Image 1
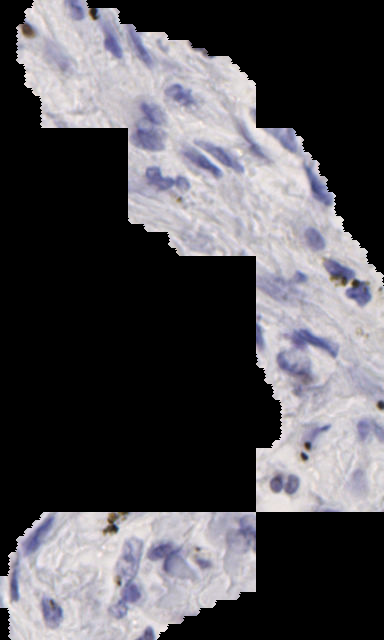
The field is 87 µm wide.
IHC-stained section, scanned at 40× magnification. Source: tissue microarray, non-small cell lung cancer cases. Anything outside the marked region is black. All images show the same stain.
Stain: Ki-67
Tissue: stroma
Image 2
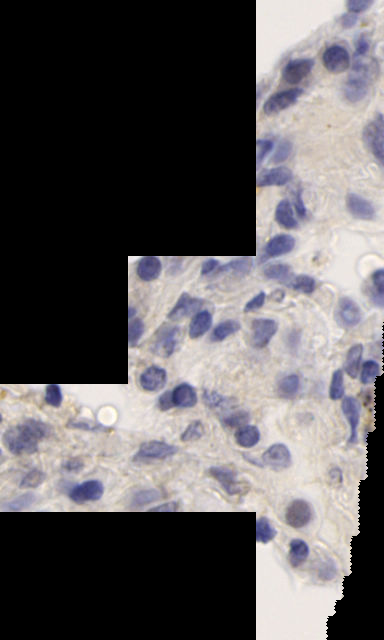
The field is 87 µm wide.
Tissue: alveoli
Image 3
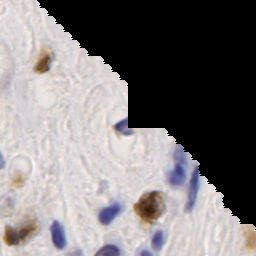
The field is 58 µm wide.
Tissue: stroma